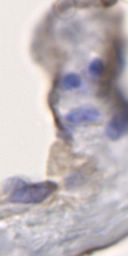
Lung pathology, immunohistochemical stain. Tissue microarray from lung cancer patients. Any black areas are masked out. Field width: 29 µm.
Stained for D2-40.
{"tissue": "alveoli"}